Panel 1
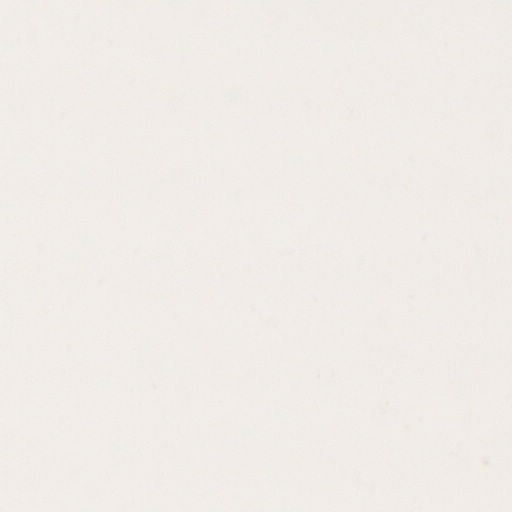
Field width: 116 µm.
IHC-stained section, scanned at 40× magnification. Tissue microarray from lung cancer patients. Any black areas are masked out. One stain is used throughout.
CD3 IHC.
Tissue type: background.
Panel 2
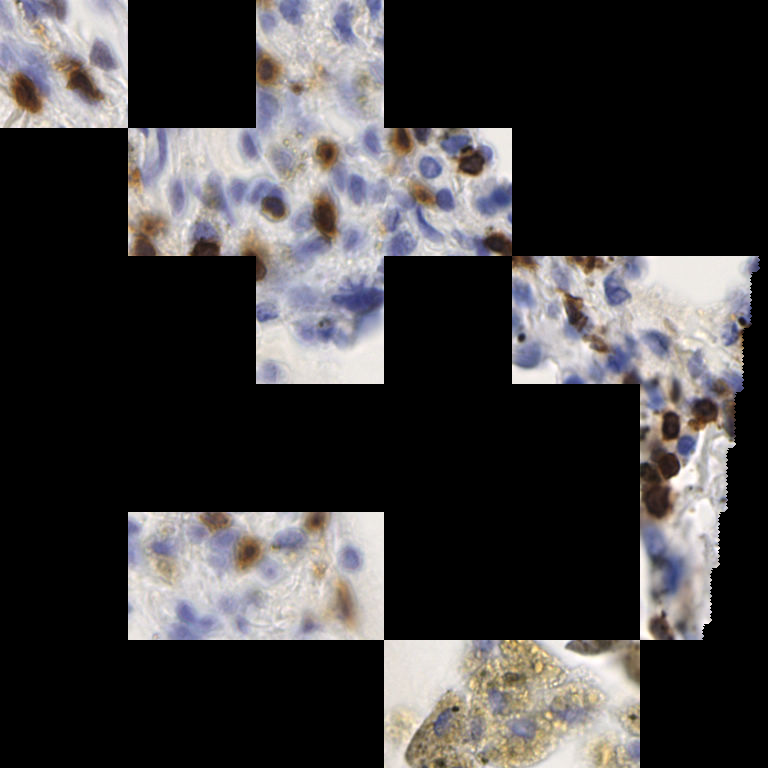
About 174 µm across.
The region was marked as alveolar tissue.